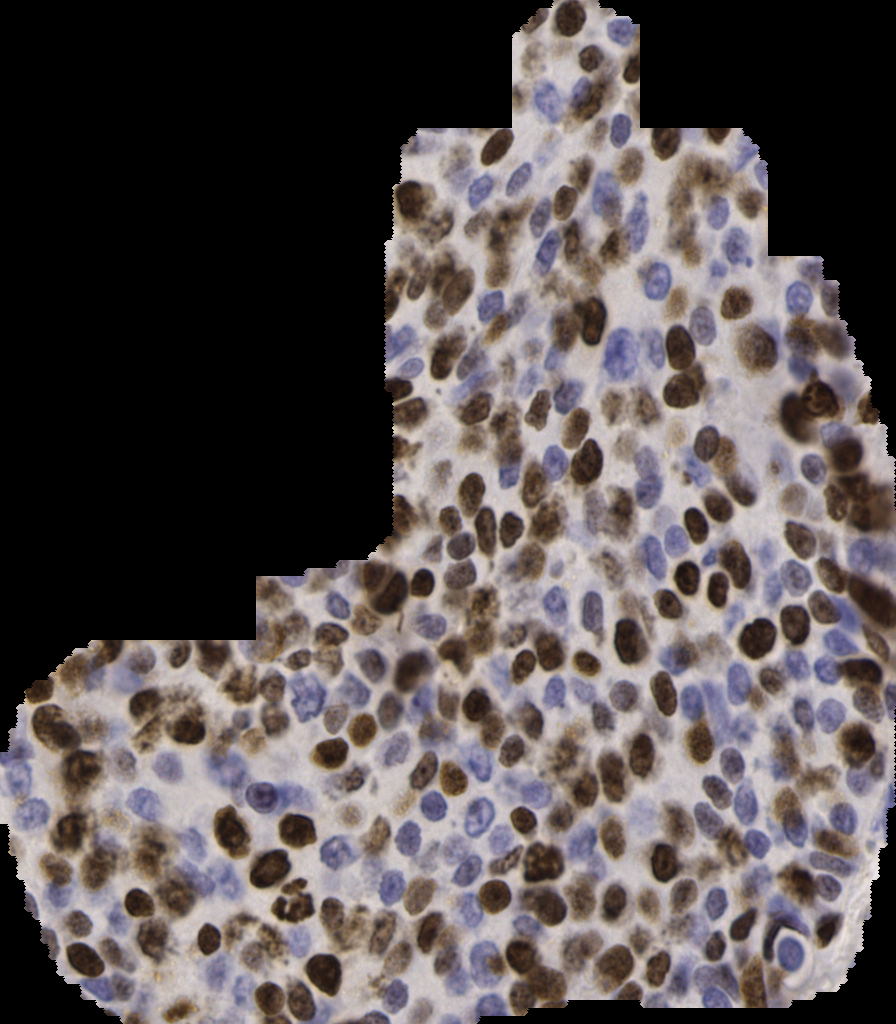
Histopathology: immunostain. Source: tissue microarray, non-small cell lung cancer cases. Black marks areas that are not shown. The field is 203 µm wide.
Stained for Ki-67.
This field shows tumor cells.